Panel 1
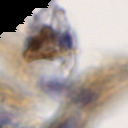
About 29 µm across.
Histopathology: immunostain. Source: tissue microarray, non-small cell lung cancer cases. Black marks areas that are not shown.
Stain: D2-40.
{"tissue": "alveoli"}
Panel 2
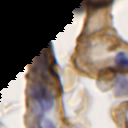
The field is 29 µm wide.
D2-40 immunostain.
{"tissue": "alveoli"}